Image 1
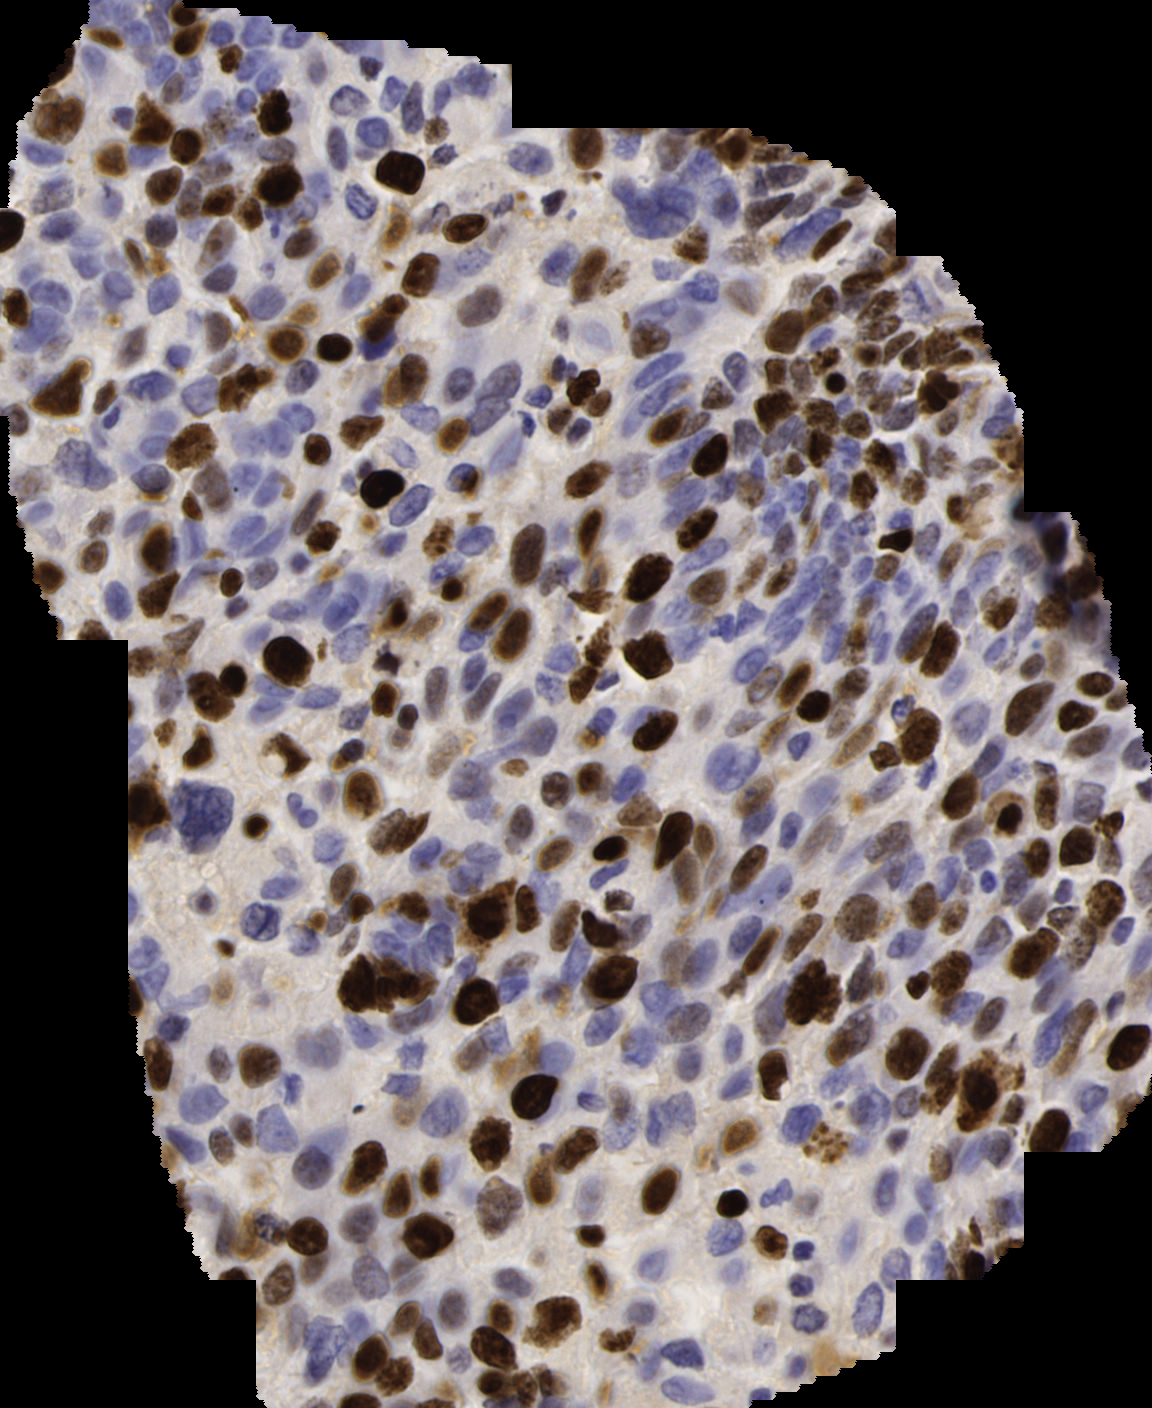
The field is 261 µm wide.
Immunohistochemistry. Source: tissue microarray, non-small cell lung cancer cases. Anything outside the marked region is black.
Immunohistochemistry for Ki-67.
The field consists mainly of tumor tissue.
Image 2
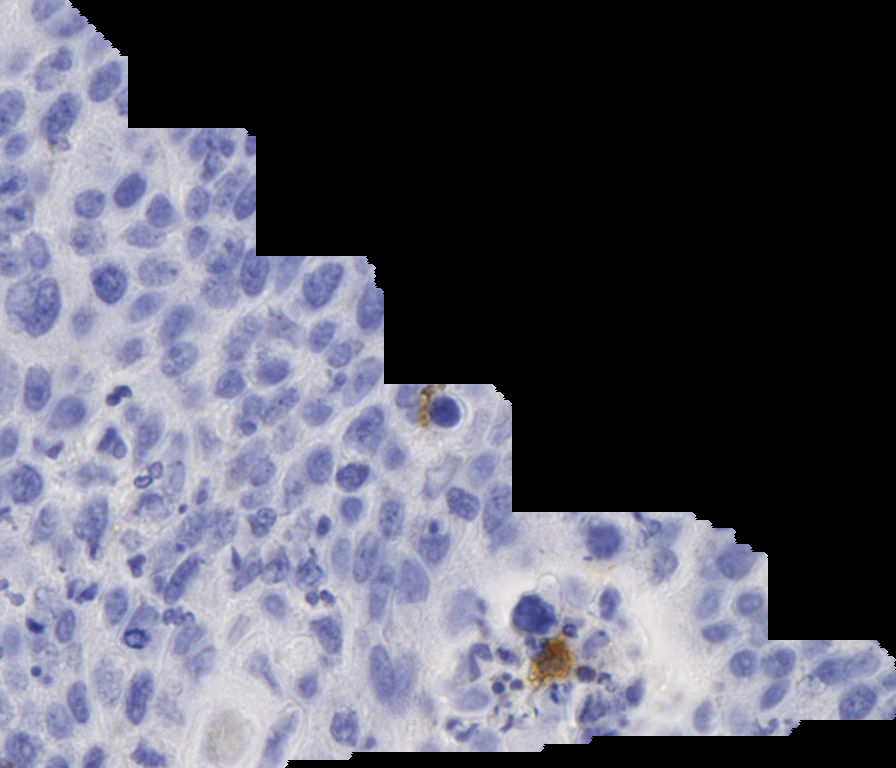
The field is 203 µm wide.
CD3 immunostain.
Predominantly tumor tissue.
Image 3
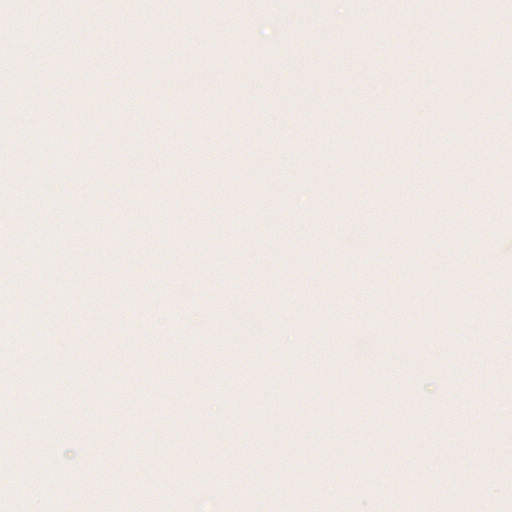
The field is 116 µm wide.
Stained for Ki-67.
Labeled "background".